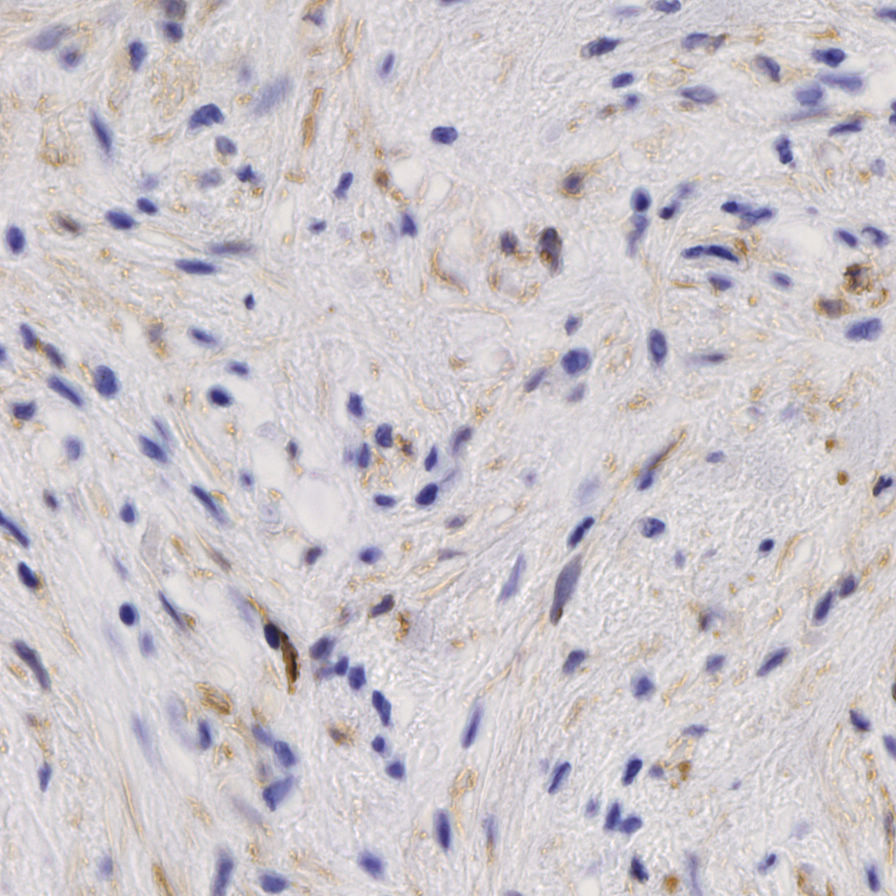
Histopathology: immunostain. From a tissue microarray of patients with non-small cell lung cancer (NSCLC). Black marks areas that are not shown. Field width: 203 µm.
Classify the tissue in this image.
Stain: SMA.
Stromal tissue.